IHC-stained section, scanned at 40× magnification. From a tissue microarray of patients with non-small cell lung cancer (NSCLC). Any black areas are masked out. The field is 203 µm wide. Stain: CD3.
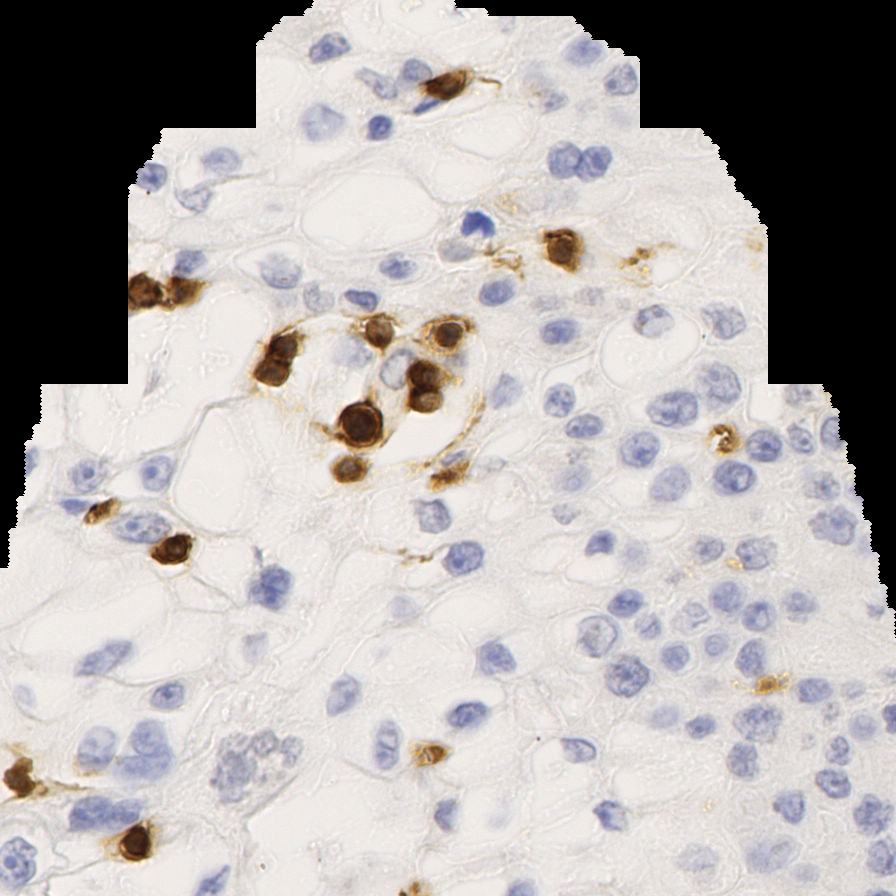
Tissue: tumor